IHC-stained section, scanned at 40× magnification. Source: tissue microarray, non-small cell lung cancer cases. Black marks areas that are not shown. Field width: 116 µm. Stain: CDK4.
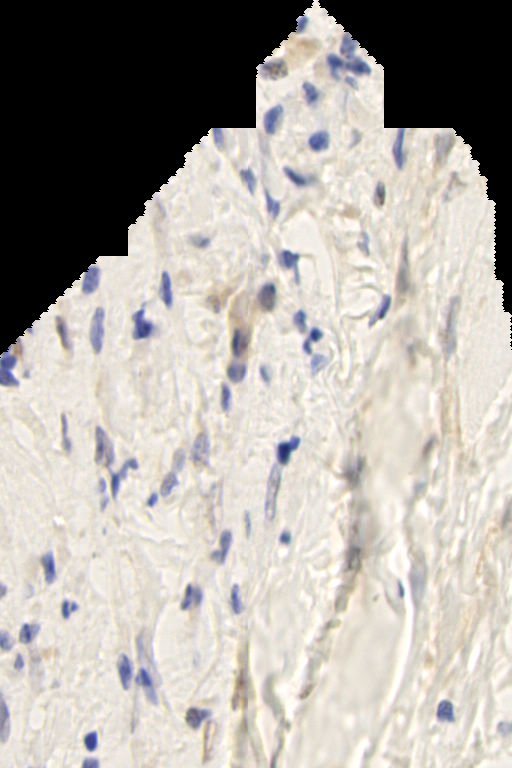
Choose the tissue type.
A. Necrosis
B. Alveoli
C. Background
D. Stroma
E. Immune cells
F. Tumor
D. Stroma